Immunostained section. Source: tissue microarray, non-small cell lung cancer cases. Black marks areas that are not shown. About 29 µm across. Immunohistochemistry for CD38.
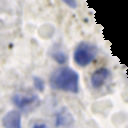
Tissue: alveoli